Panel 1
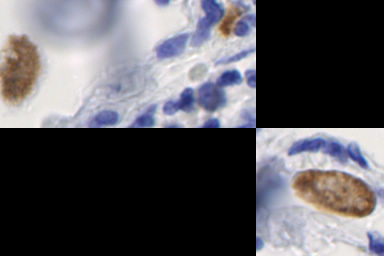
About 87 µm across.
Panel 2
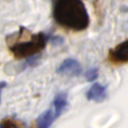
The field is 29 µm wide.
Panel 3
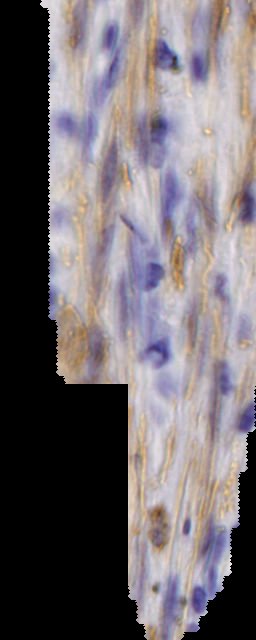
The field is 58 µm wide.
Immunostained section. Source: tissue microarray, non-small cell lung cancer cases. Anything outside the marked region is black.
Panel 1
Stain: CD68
Tissue: alveoli
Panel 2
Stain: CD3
Tissue: alveoli
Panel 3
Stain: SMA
Tissue: stroma